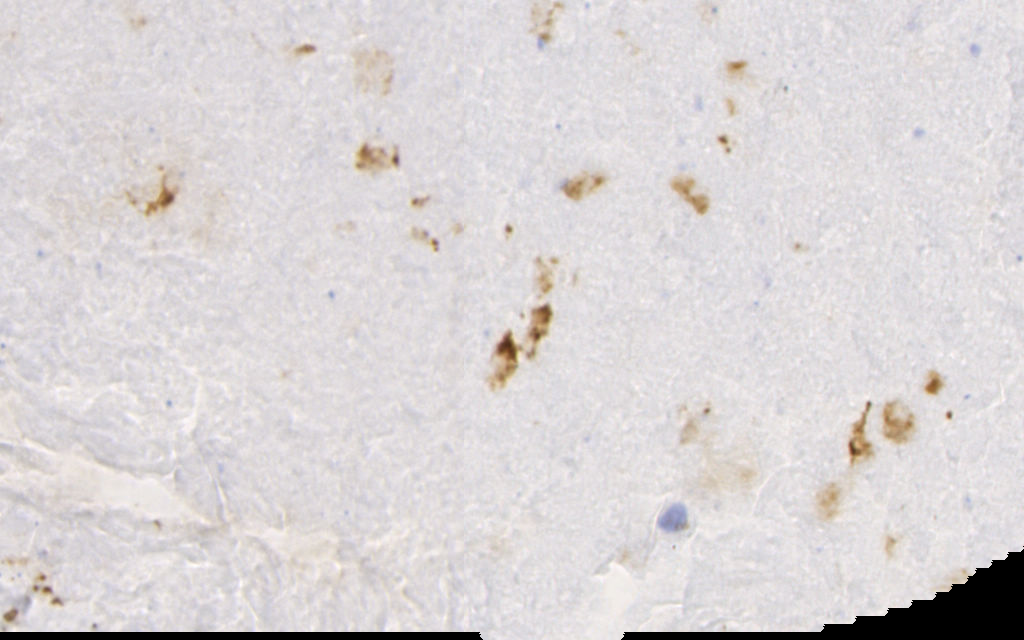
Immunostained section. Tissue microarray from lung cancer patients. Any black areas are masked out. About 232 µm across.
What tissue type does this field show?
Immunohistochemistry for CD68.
Necrosis.